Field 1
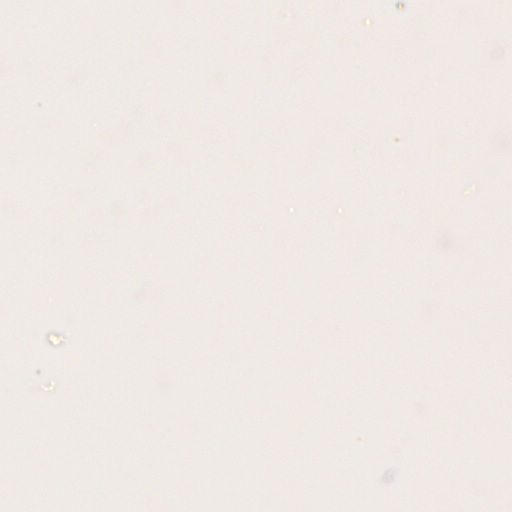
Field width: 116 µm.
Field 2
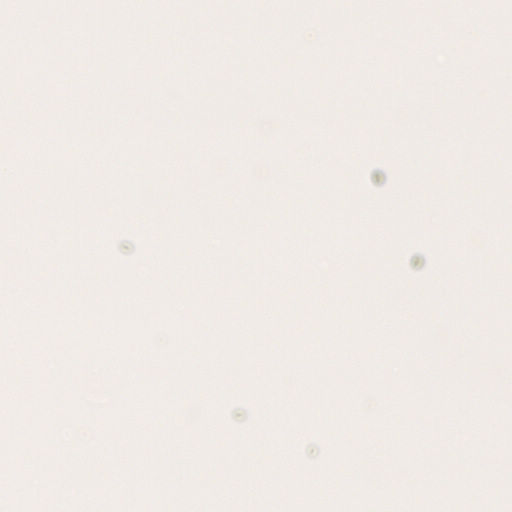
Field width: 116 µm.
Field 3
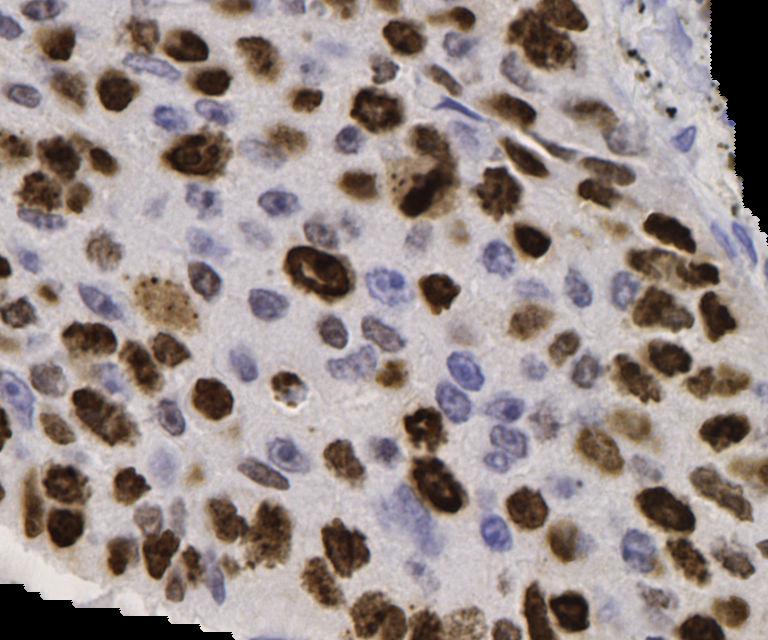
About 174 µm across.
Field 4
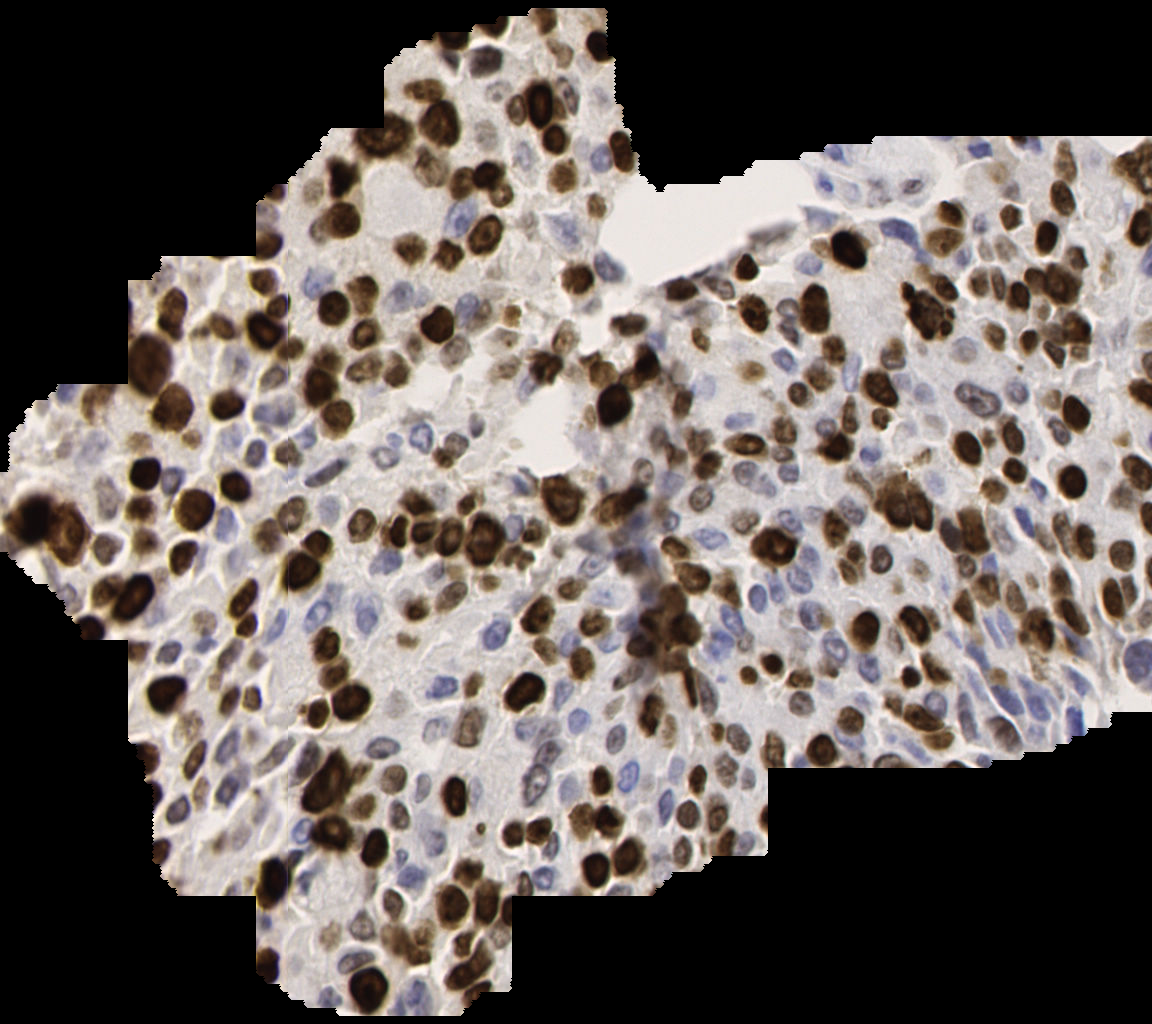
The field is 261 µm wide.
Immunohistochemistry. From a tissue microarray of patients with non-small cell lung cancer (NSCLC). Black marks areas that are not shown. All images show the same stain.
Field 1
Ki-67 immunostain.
Background.
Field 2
Labeled "background".
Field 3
Predominantly tumor tissue.
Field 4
Tissue type: tumor tissue.